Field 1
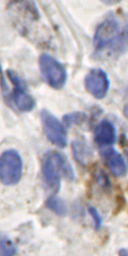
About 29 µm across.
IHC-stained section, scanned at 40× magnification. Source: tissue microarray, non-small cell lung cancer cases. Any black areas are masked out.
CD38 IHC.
{"tissue": "alveoli"}
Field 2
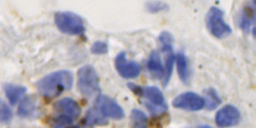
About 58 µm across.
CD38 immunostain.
{"tissue": "alveoli"}
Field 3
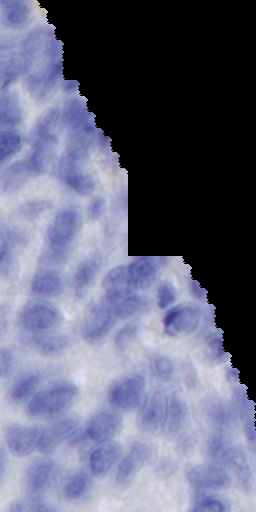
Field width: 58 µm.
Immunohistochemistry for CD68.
{"tissue": "tumor"}